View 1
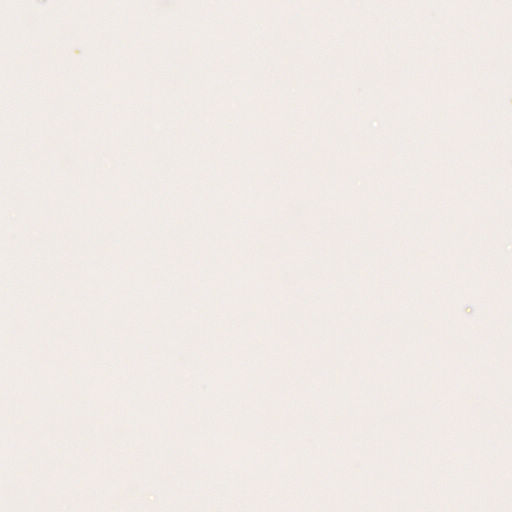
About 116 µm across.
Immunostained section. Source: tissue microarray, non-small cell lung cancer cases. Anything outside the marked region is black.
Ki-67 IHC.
Tissue type: background.
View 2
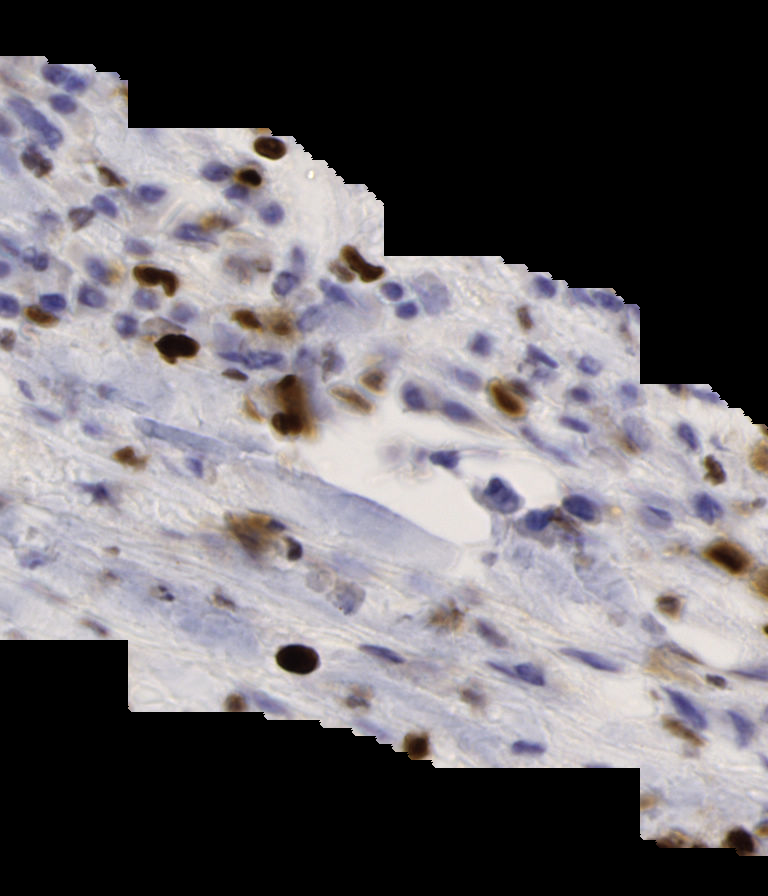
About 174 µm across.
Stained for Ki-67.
The region was marked as stromal tissue.
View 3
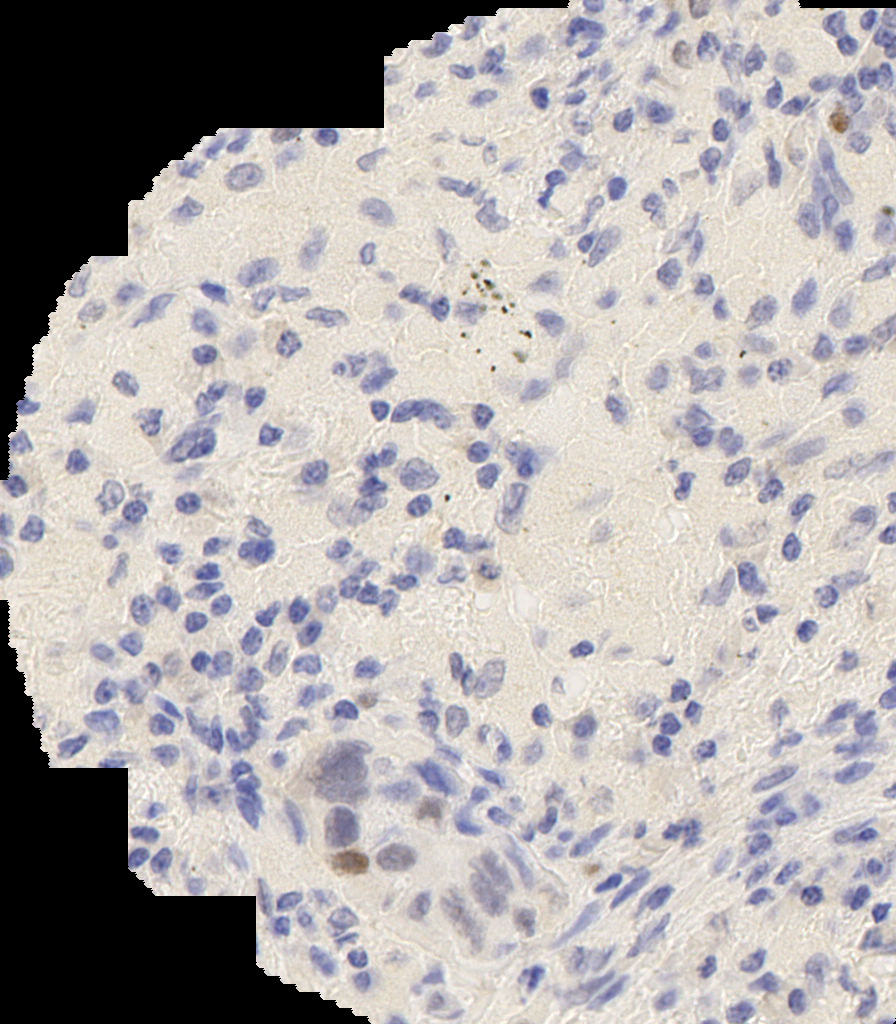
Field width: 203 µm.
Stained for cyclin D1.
Tissue type: stromal tissue.